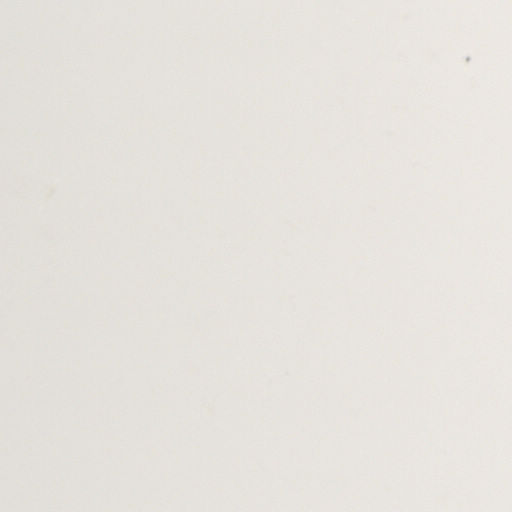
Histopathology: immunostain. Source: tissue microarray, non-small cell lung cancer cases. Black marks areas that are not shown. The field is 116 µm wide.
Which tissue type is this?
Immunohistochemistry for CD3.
Background.